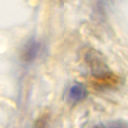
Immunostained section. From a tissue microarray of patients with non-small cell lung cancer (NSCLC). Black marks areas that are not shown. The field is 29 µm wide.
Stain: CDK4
Tissue: alveoli